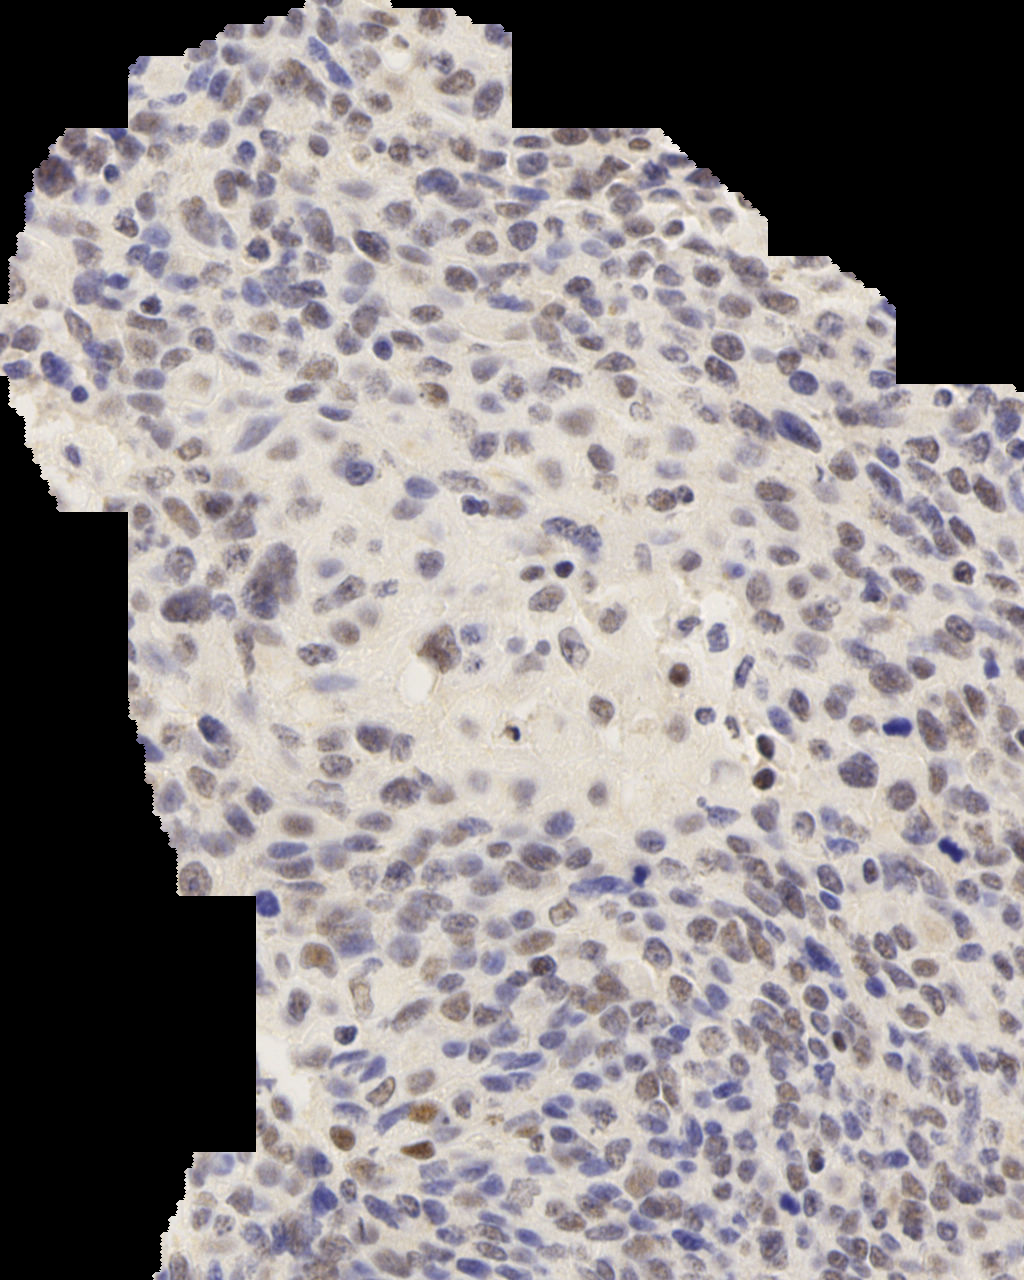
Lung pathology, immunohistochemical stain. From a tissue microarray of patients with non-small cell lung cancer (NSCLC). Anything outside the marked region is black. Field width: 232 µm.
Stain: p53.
Tissue type: tumor.